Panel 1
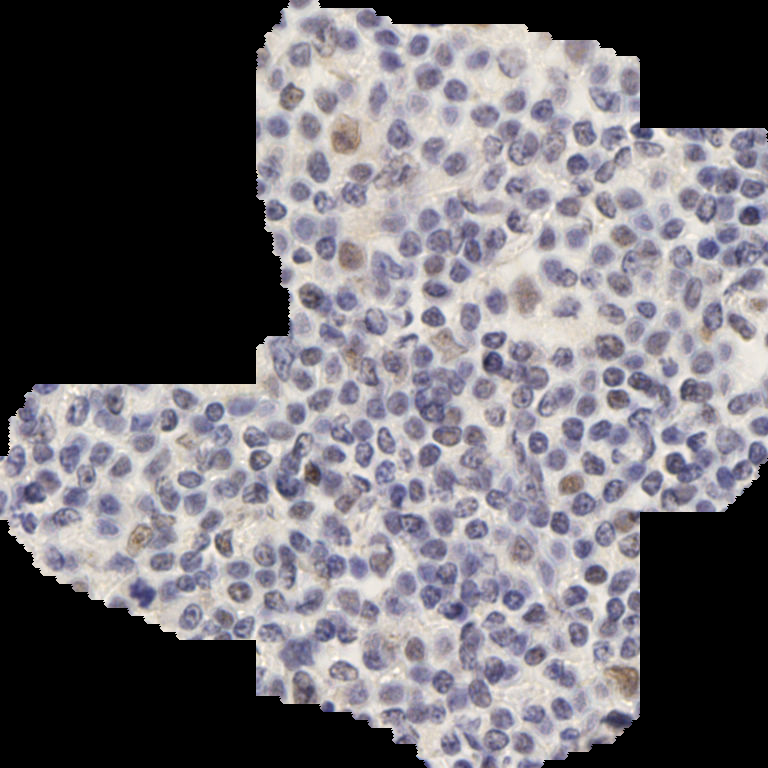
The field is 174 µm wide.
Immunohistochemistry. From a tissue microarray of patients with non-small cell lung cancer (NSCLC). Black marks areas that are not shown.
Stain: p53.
Immune cells.
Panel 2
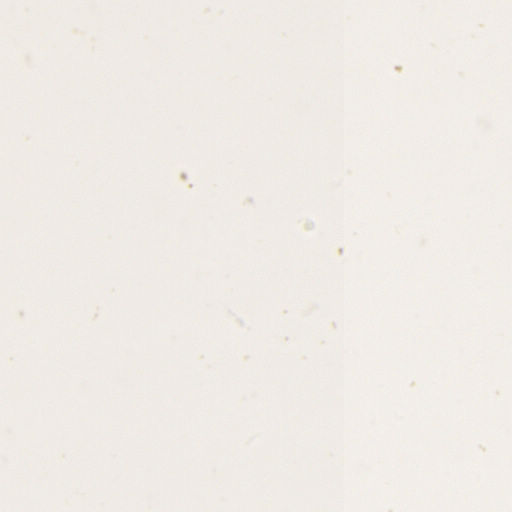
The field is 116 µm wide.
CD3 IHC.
Labeled "background".